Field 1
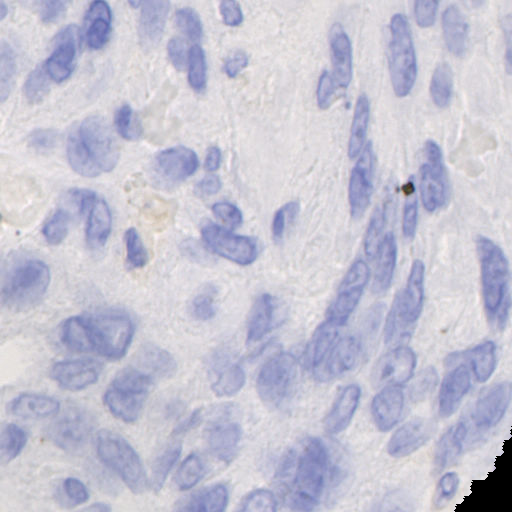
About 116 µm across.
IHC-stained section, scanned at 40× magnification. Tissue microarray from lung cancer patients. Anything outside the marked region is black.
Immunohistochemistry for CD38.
The field consists mainly of tumor cells.
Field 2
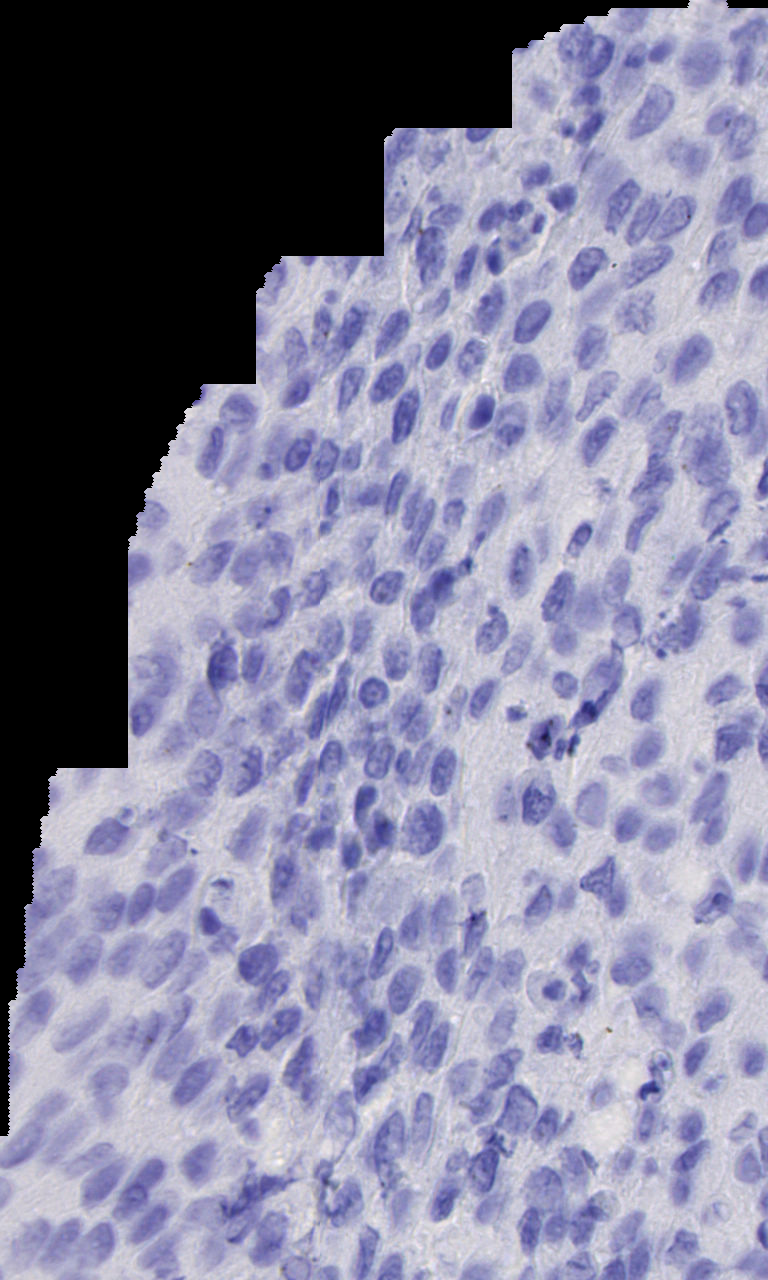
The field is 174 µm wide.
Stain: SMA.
The field consists mainly of tumor cells.
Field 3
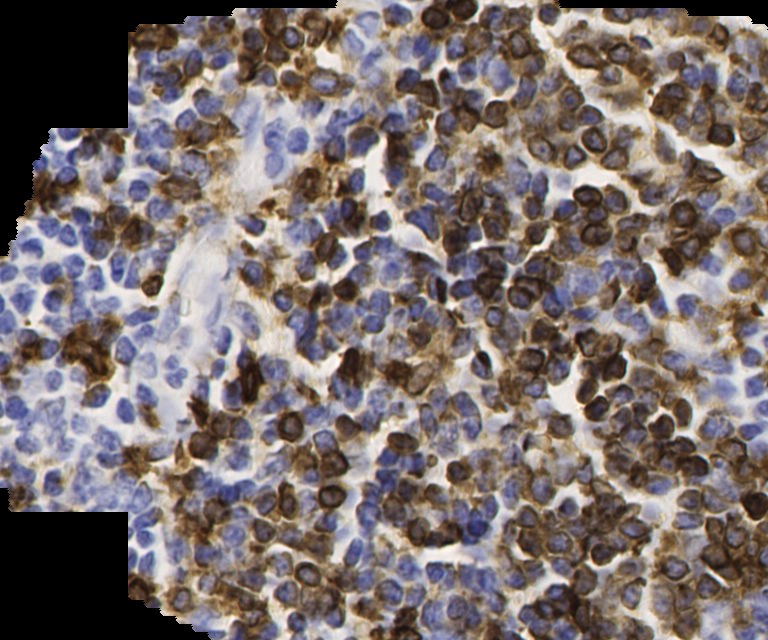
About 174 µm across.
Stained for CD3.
The region was marked as immune cells.